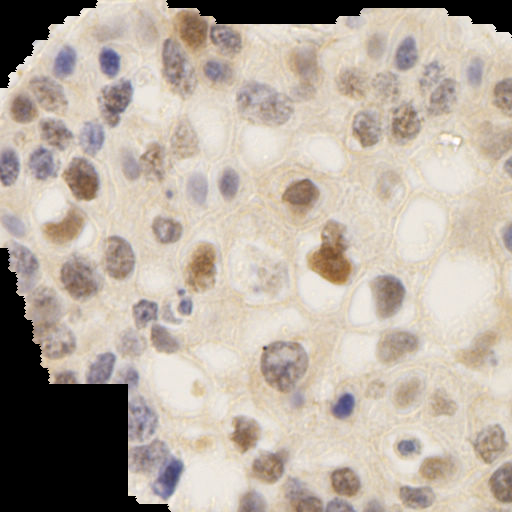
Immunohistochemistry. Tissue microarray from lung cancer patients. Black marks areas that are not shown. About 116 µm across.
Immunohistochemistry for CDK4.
The field consists mainly of tumor.